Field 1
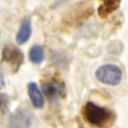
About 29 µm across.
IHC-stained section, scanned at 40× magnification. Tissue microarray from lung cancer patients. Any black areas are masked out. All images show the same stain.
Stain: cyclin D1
Tissue: alveoli
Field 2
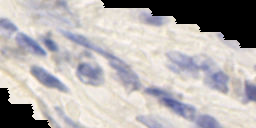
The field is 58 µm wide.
Tissue: stroma